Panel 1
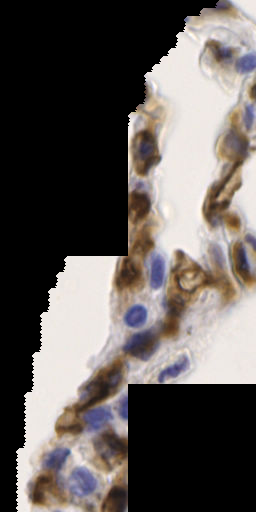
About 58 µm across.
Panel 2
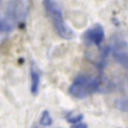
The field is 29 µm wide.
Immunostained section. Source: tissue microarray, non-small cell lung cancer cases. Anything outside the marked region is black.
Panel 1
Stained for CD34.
Tissue type: alveolar tissue.
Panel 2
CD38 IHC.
Tissue type: alveolar tissue.